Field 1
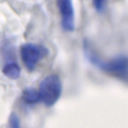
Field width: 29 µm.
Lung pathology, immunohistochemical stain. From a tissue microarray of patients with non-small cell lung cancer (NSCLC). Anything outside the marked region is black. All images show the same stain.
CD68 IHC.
{"tissue": "alveoli"}
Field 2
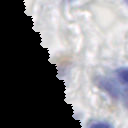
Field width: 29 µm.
{"tissue": "alveoli"}